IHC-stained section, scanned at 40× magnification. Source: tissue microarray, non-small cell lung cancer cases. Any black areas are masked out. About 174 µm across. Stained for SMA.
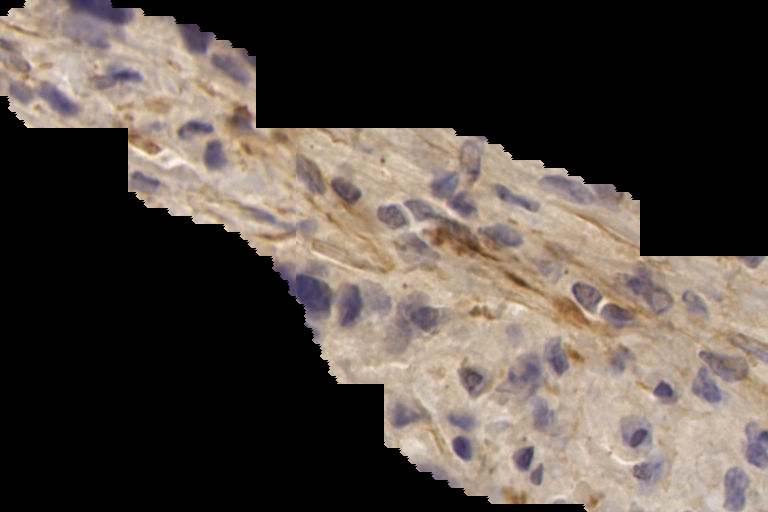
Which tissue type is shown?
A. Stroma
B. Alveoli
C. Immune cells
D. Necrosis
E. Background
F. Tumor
A. Stroma